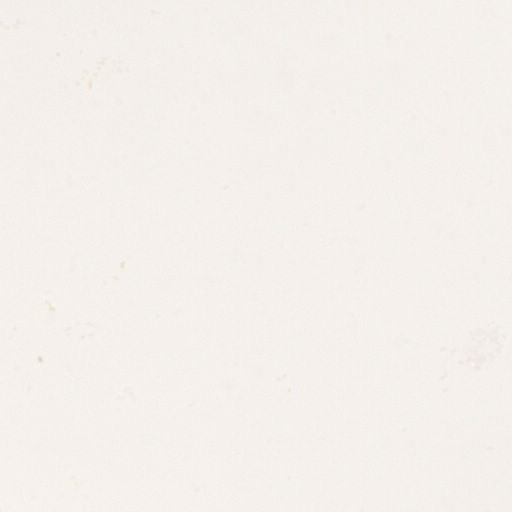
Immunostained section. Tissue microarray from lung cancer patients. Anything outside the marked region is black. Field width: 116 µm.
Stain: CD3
Tissue: background